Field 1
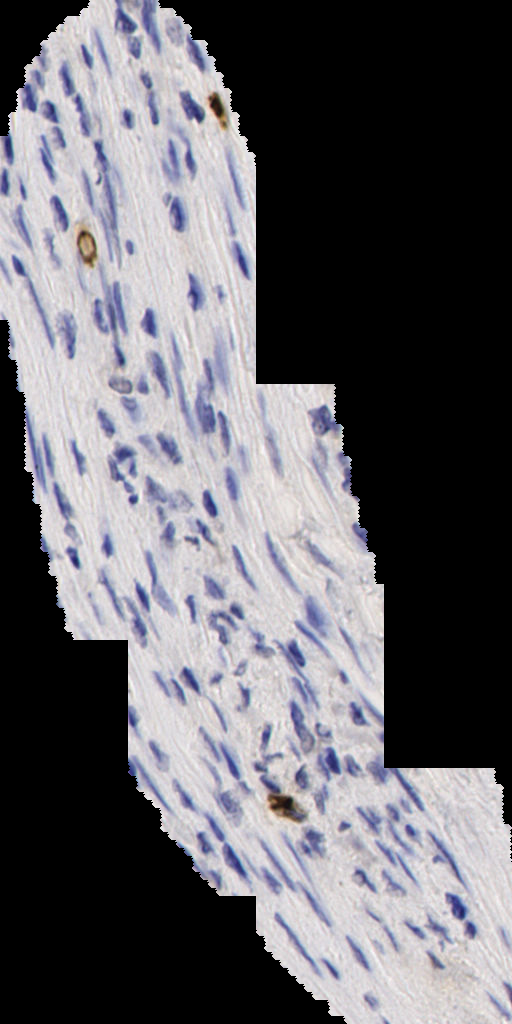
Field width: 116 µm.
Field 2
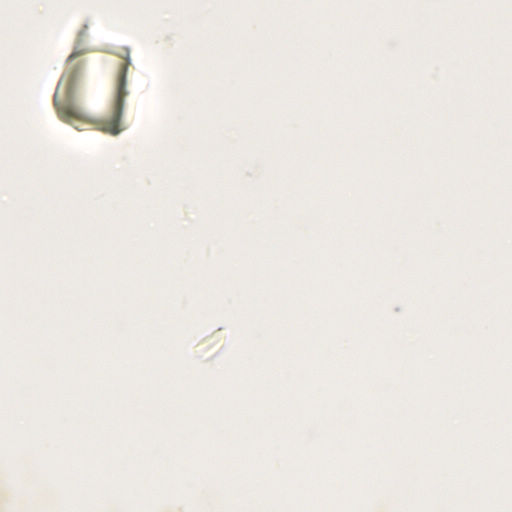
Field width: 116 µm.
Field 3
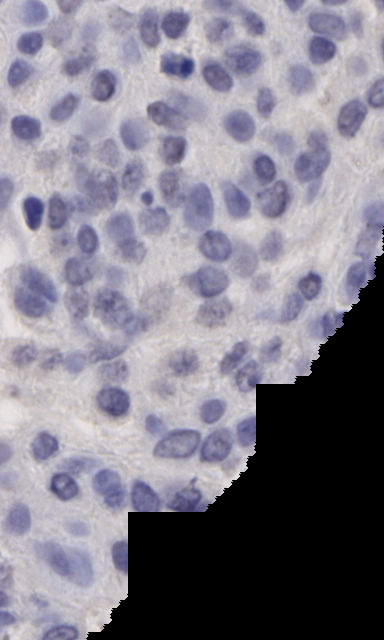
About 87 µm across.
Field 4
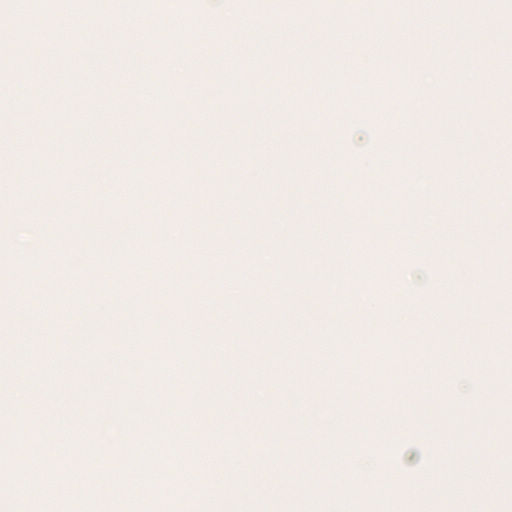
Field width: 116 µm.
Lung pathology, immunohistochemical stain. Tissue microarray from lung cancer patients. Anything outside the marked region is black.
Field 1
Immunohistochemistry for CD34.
Stromal tissue.
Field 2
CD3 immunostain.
Tissue type: background.
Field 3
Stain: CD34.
This field shows tumor cells.
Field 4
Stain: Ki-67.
Labeled "background".